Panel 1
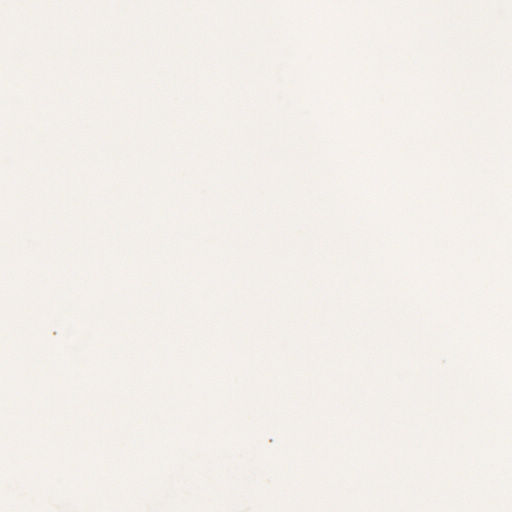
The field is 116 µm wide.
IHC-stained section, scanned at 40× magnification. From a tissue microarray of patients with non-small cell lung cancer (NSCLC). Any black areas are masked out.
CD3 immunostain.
Background.
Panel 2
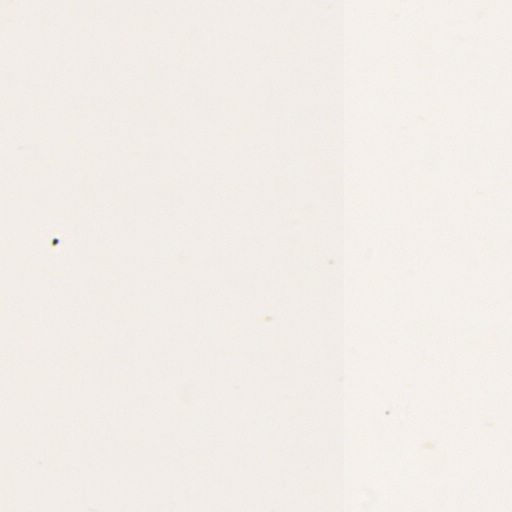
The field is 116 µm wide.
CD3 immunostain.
Tissue type: background.
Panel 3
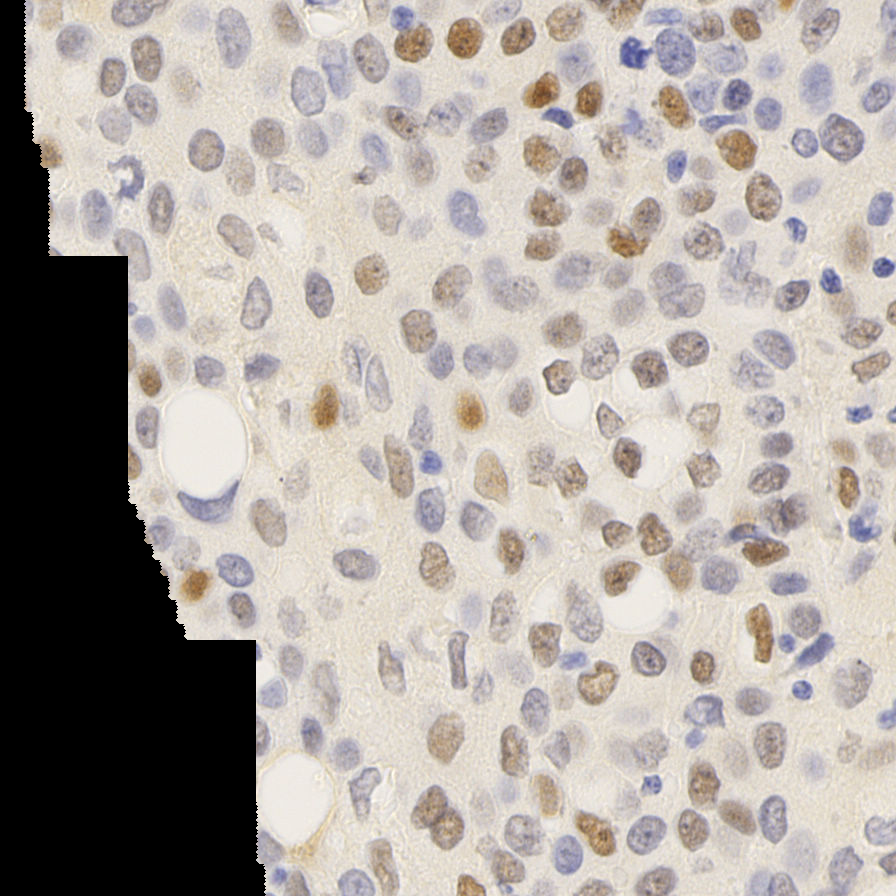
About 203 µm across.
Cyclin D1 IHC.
Predominantly tumor tissue.
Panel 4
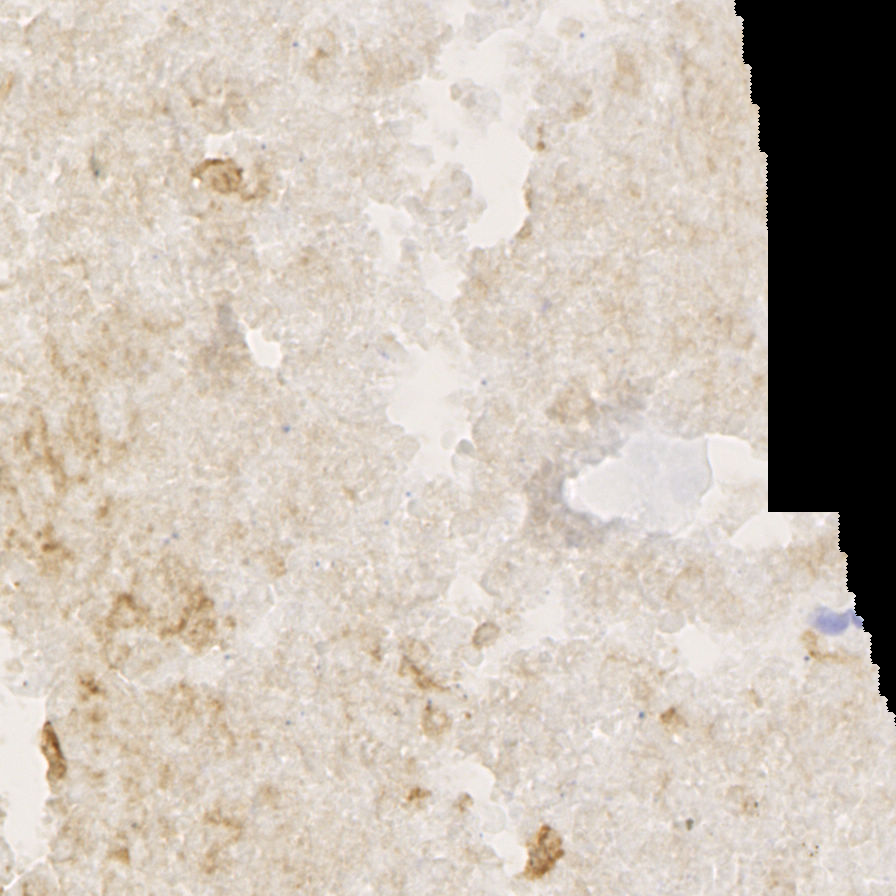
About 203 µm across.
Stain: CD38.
Necrosis.